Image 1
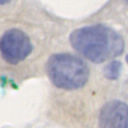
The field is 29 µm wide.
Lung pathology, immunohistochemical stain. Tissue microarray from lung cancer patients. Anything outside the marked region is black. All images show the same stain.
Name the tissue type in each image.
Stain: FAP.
Alveoli.
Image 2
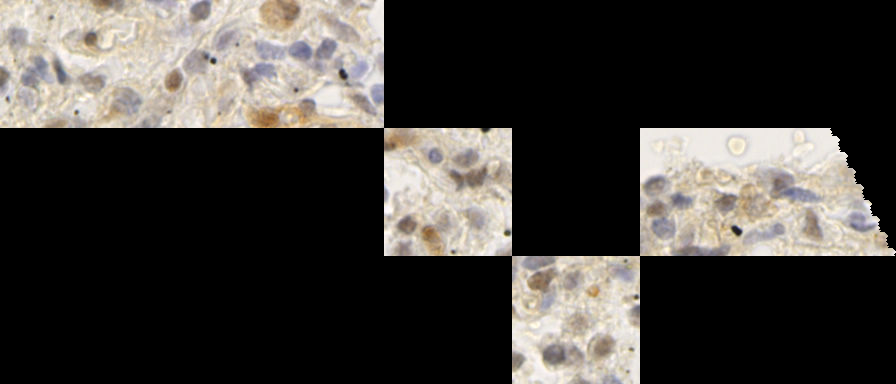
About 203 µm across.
Alveoli.